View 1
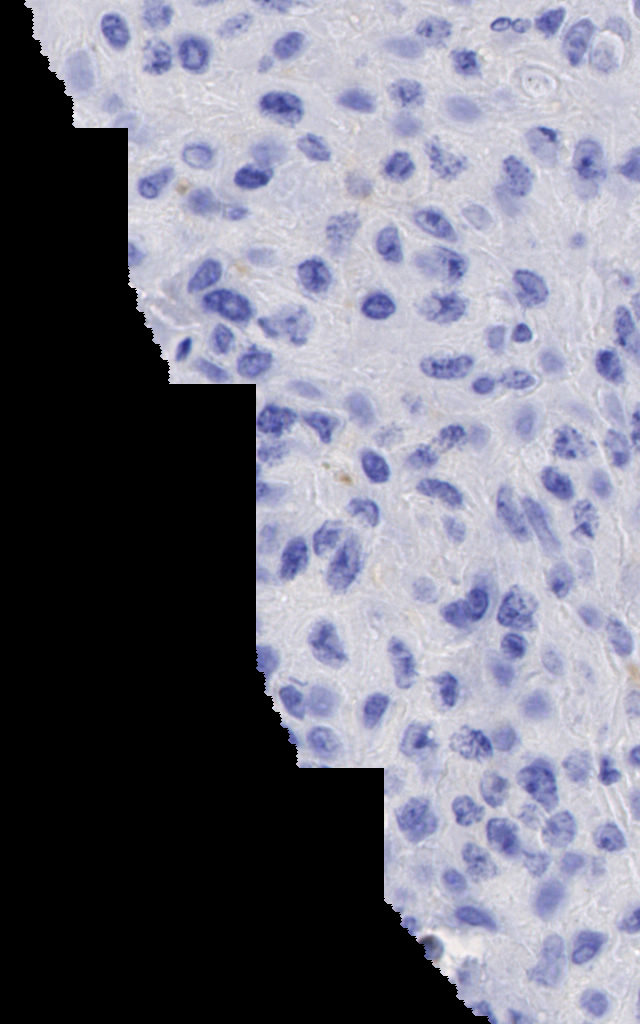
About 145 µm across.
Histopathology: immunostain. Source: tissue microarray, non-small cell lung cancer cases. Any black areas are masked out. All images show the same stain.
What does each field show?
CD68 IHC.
Tumor cells.
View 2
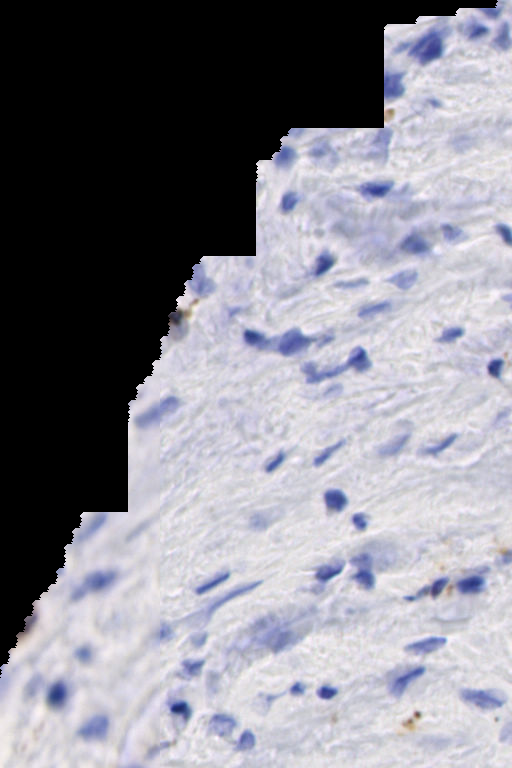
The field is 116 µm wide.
Stromal tissue.
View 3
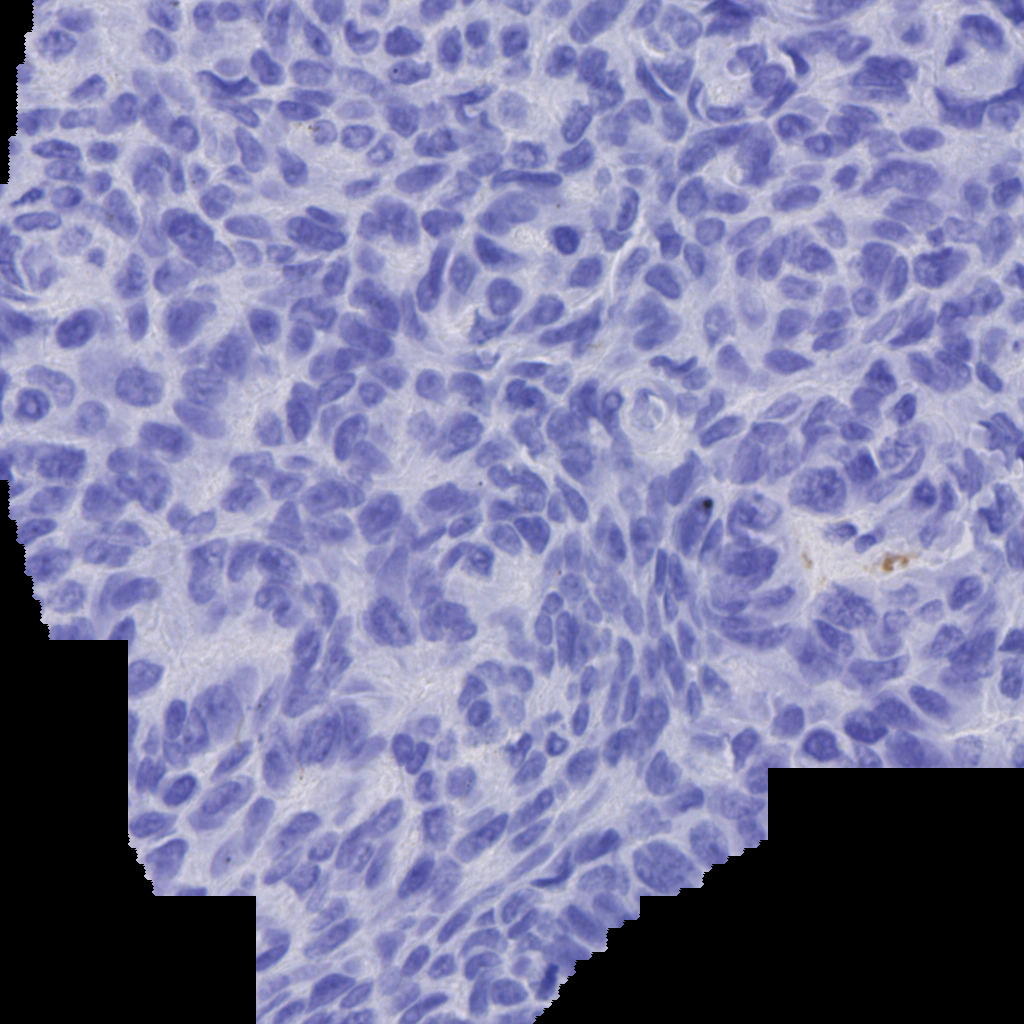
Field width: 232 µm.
Tumor cells.